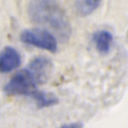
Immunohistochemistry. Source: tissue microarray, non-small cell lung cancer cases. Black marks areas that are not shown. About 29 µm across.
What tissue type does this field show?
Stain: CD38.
Alveolar tissue.